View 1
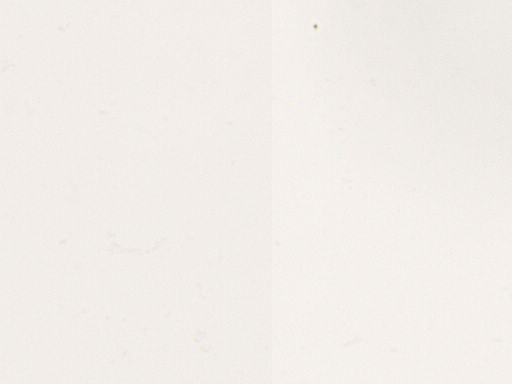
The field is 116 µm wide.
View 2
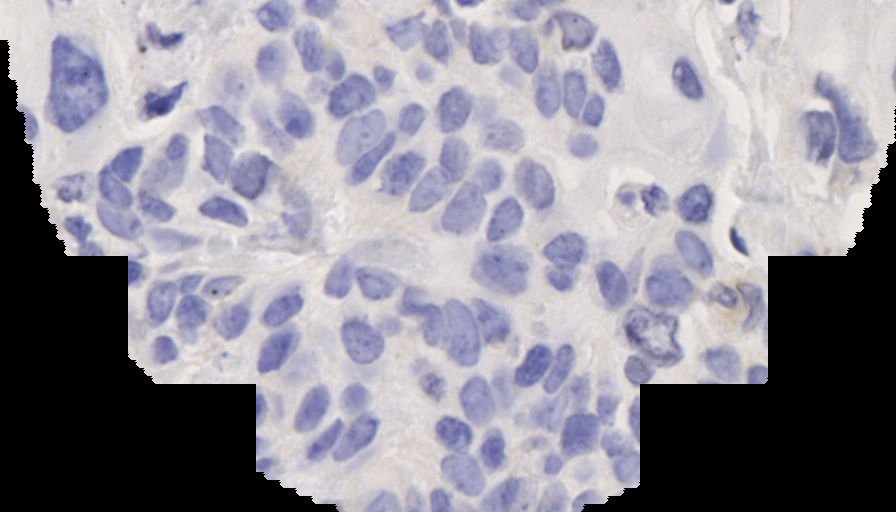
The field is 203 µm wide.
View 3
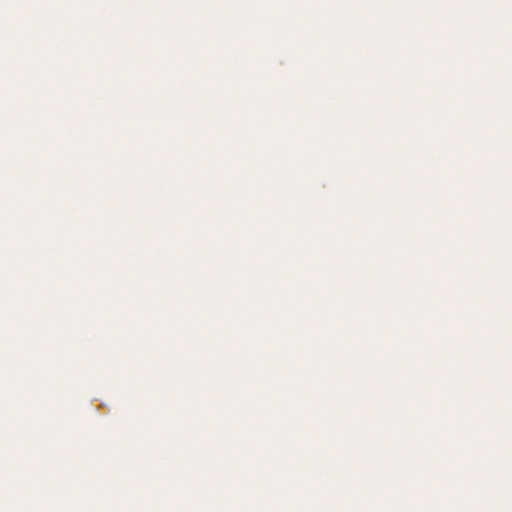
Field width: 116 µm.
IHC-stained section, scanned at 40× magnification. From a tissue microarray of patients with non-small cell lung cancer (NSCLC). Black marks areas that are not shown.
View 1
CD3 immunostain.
Tissue type: background.
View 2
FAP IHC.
Predominantly tumor tissue.
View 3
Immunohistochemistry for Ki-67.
Labeled "background".